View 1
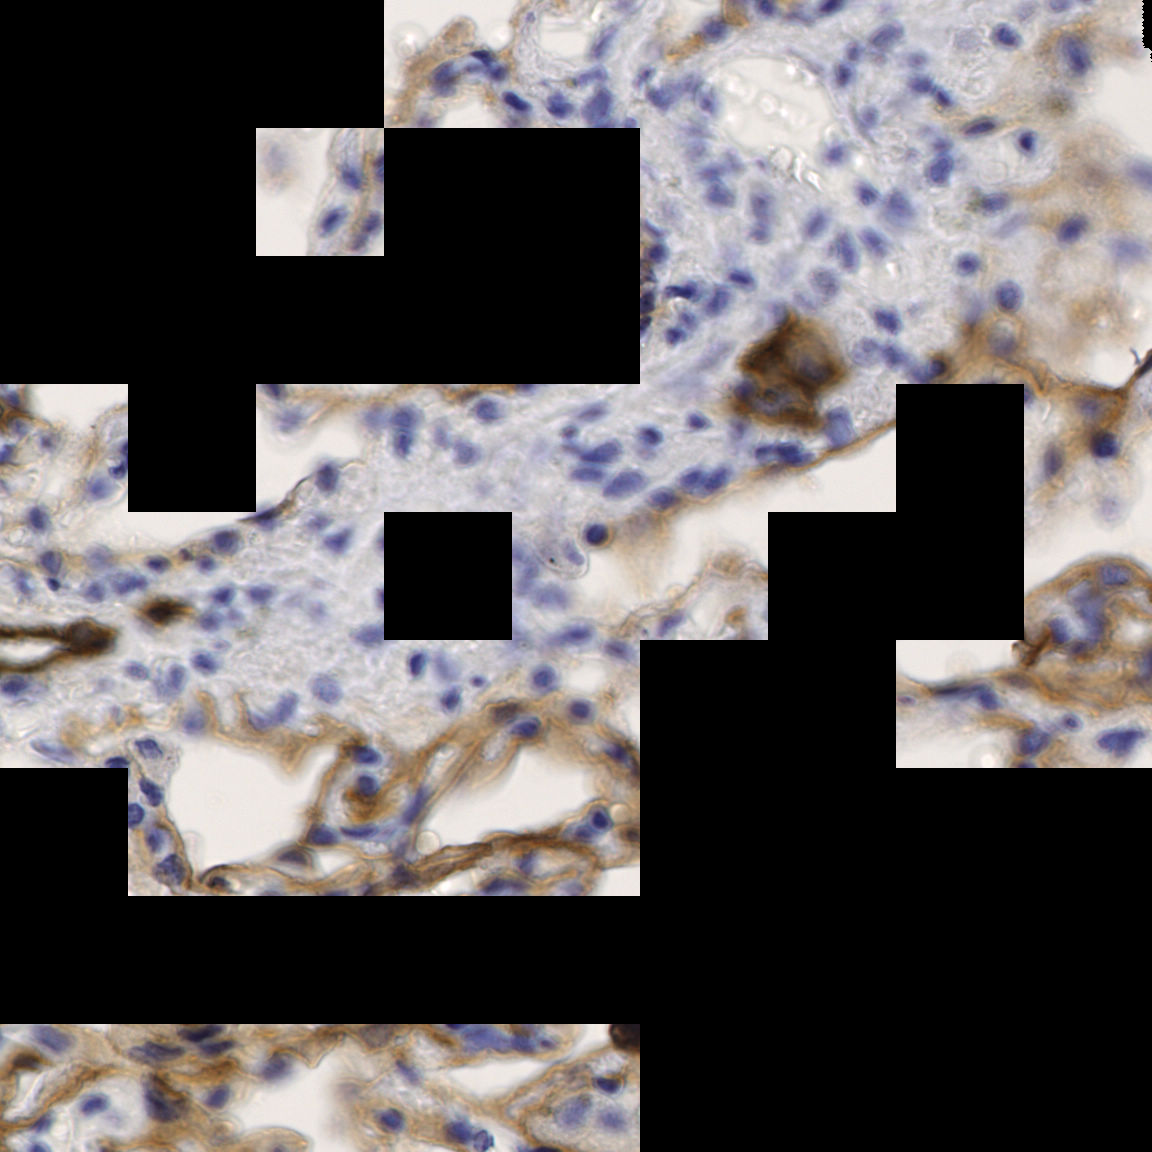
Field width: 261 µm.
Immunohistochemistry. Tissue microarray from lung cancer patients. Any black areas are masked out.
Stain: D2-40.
Alveolar tissue.
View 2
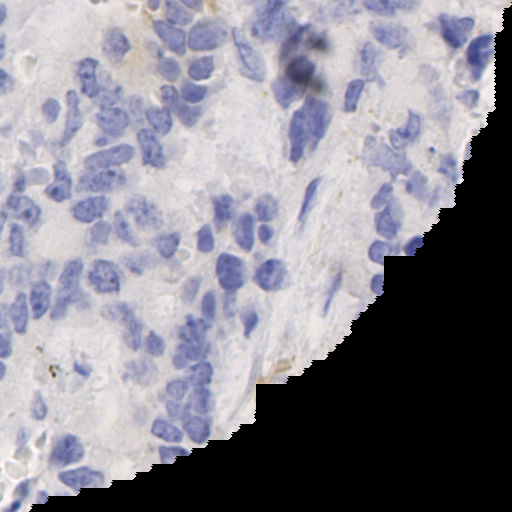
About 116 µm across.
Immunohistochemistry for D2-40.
The region was marked as tumor tissue.
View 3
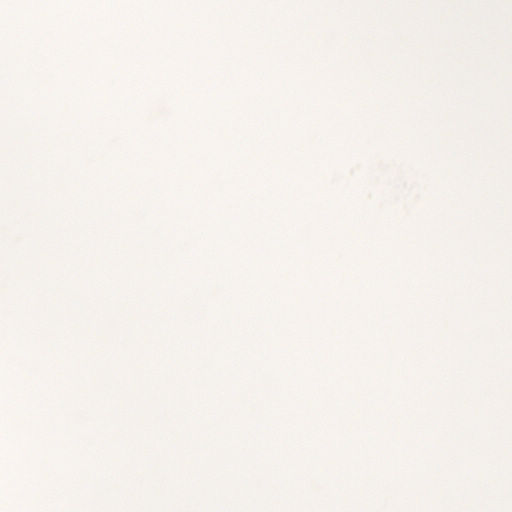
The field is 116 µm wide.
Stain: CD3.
Tissue type: background.